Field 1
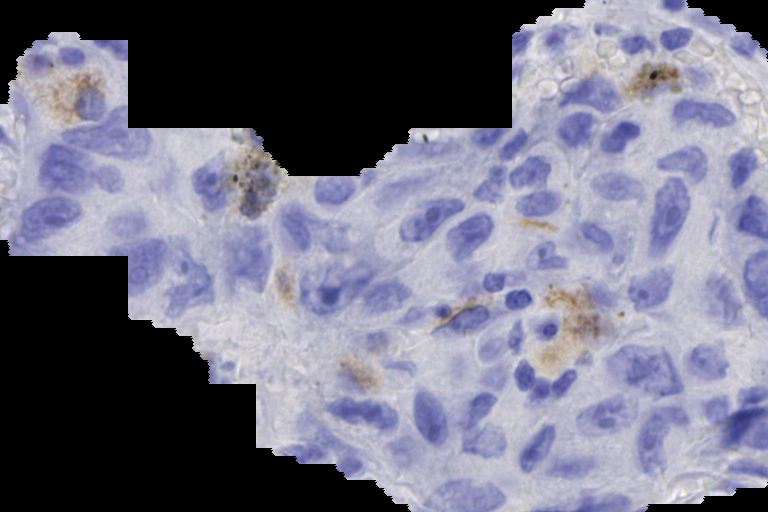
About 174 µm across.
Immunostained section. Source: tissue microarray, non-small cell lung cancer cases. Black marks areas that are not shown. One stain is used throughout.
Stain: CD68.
This field shows tumor.
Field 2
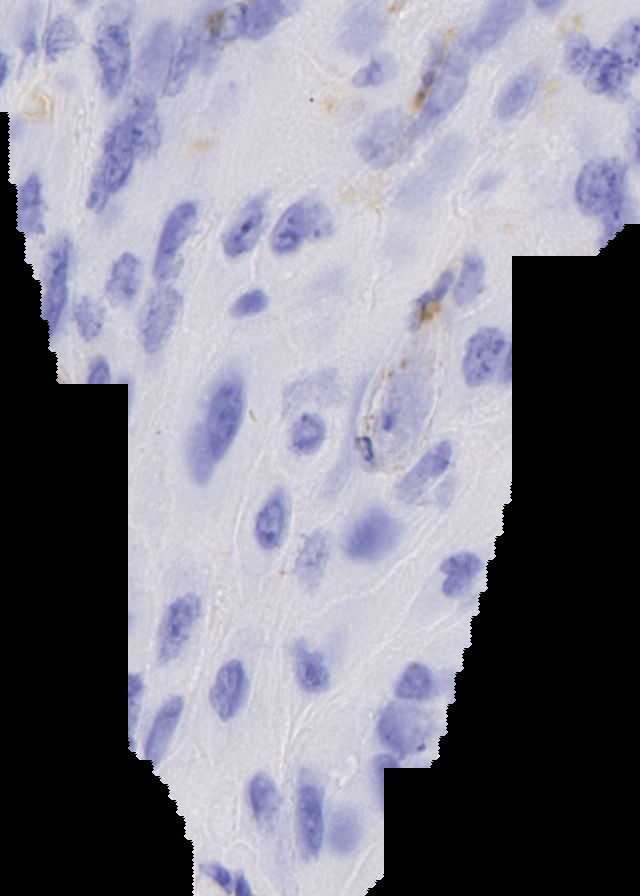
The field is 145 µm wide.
Tumor.
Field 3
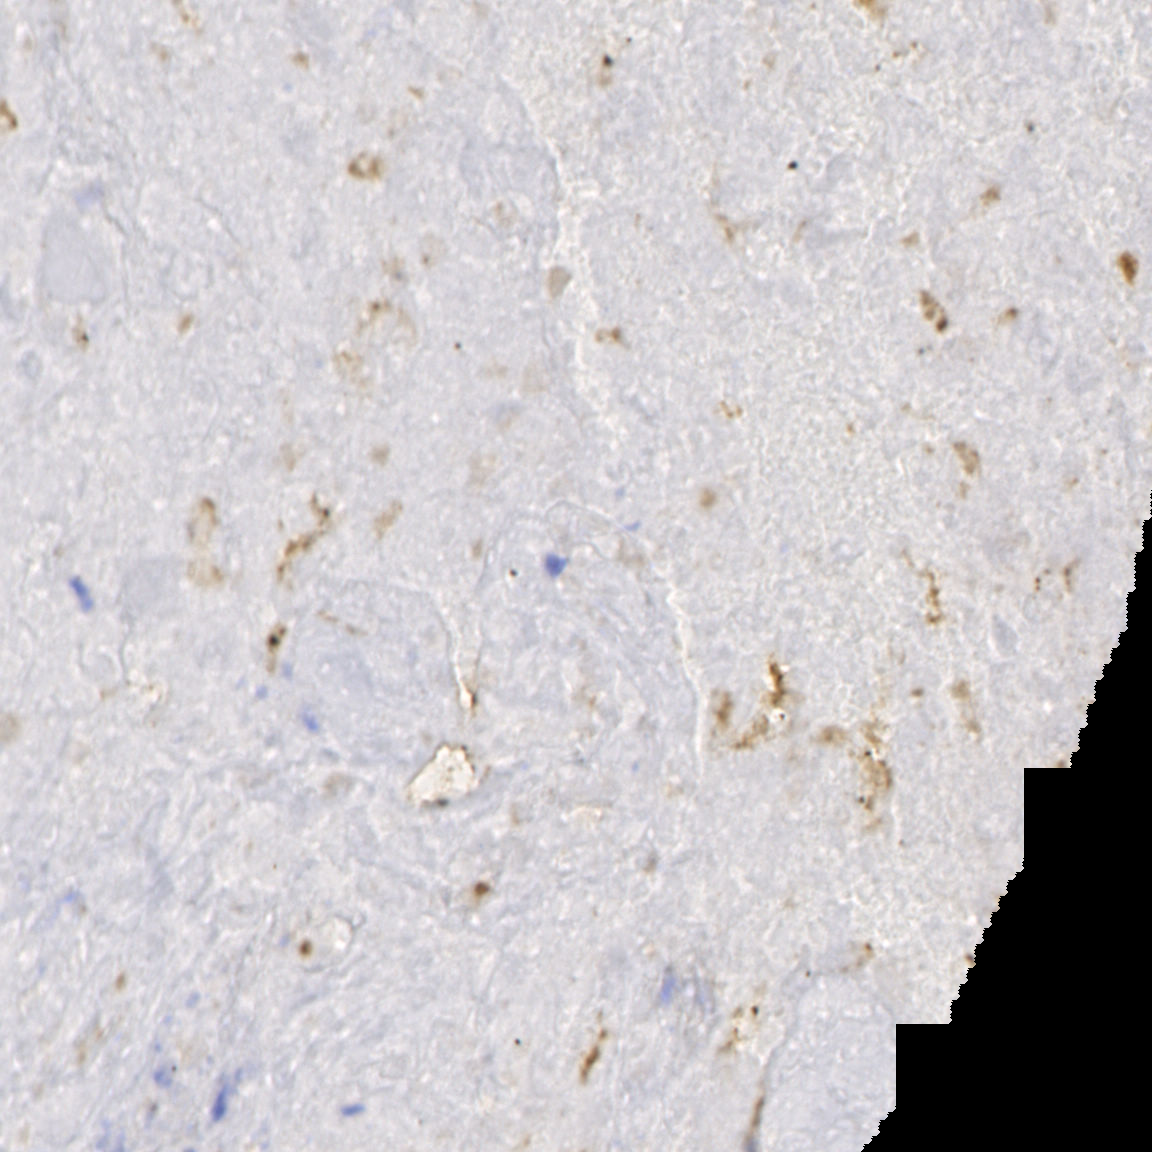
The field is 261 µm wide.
The region was marked as necrosis.